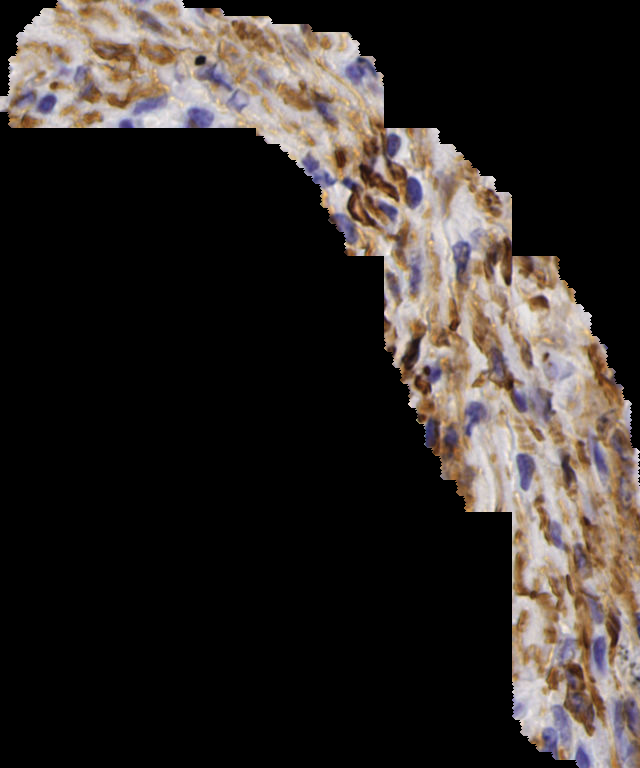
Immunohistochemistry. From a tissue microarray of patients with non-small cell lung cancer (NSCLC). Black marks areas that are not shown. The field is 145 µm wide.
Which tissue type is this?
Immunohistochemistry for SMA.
Stromal tissue.